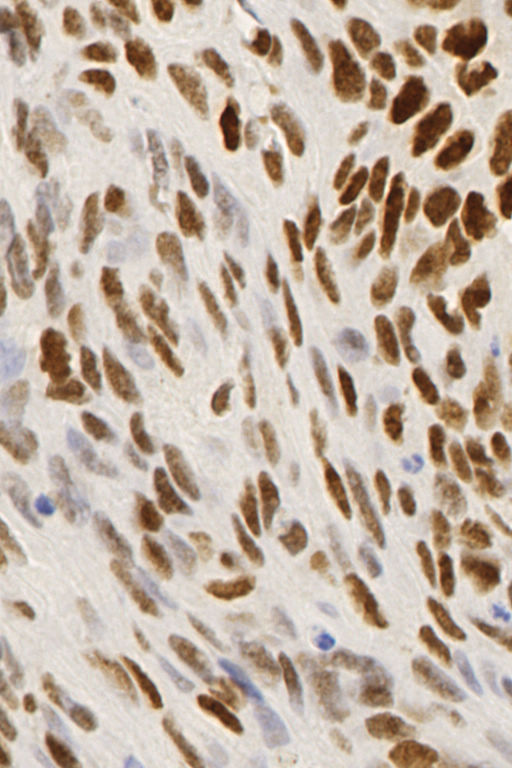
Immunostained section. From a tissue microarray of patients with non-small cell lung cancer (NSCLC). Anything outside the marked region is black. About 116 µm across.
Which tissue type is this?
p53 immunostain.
Tumor.